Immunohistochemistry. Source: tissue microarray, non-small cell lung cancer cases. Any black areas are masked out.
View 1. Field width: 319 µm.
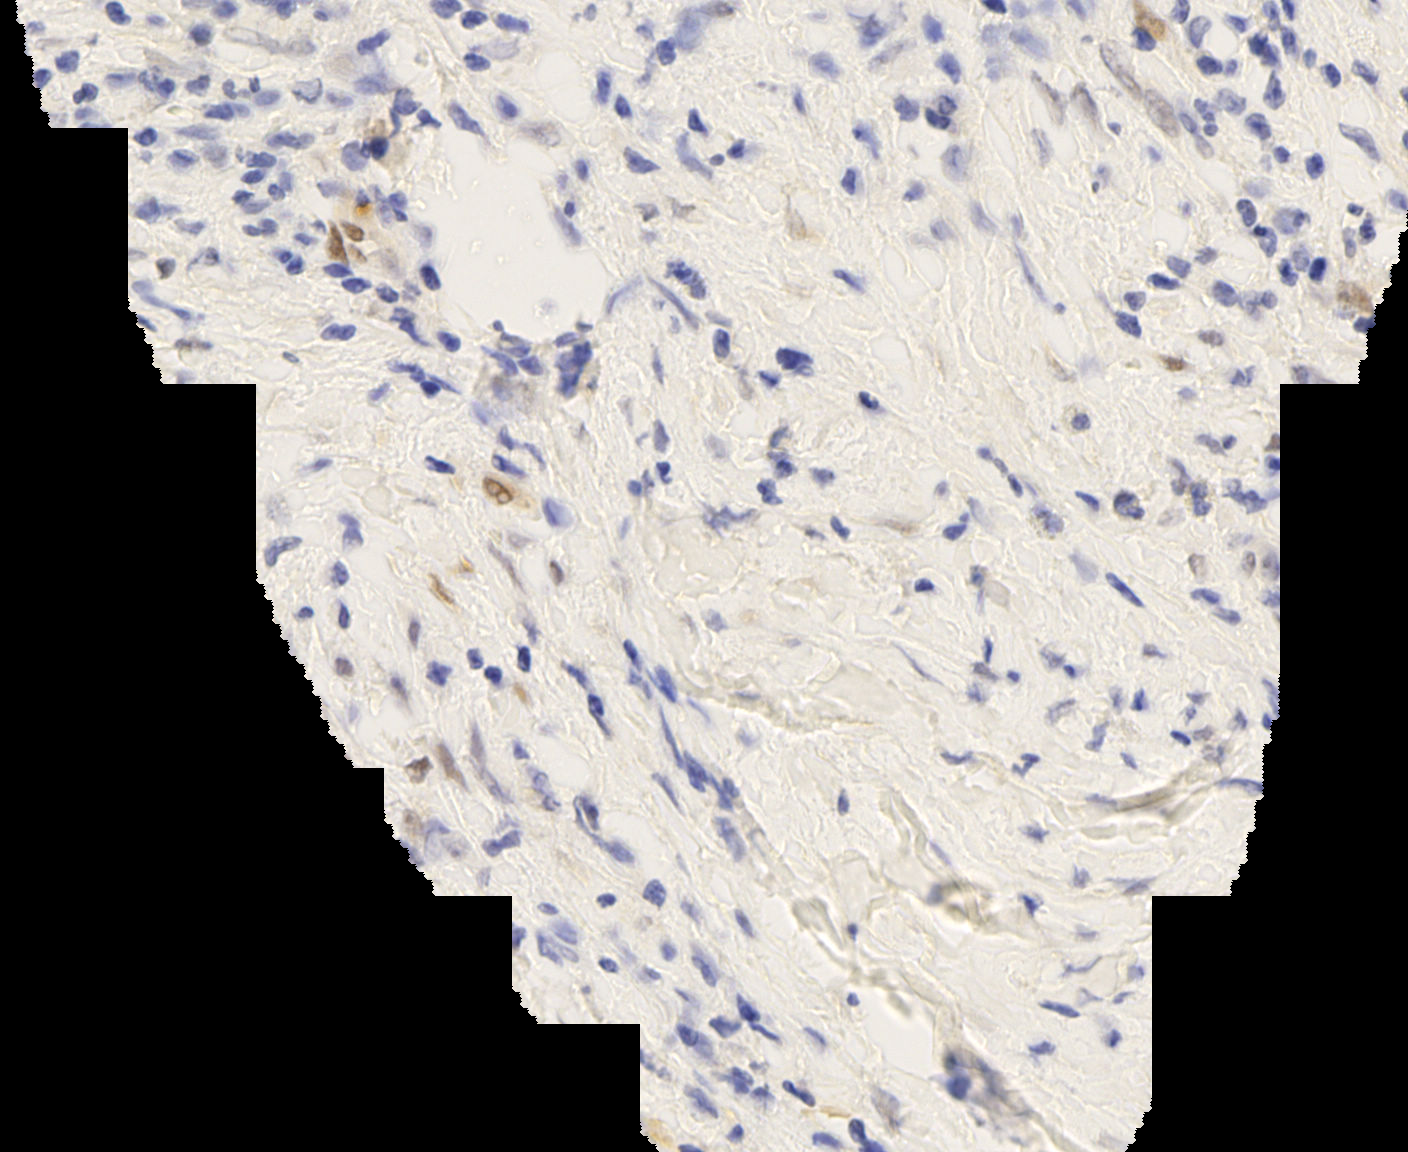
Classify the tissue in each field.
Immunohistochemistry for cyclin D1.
Stroma.
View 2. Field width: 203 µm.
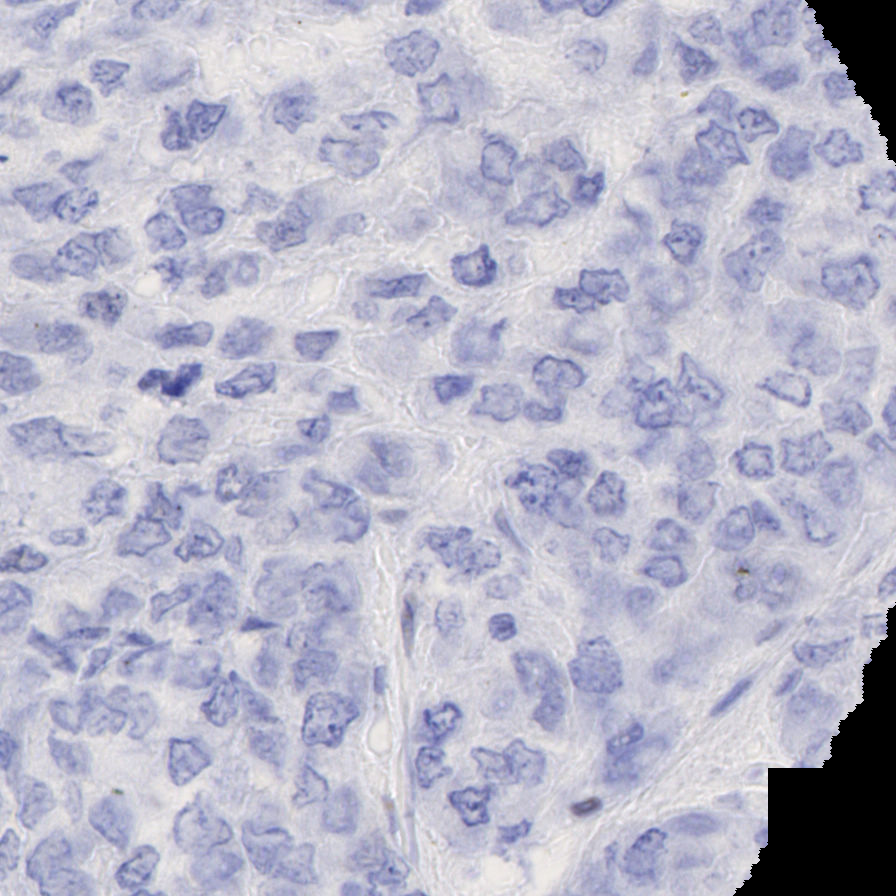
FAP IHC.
Tumor tissue.
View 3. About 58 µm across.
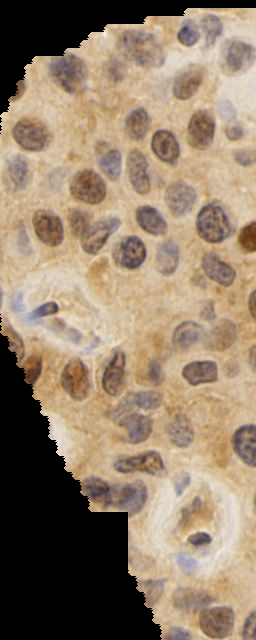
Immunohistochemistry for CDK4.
Tumor tissue.